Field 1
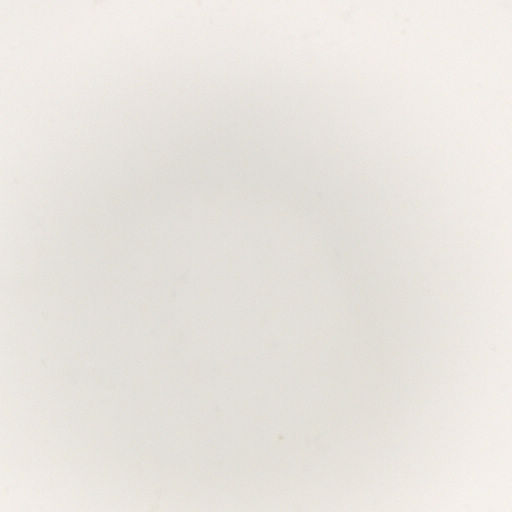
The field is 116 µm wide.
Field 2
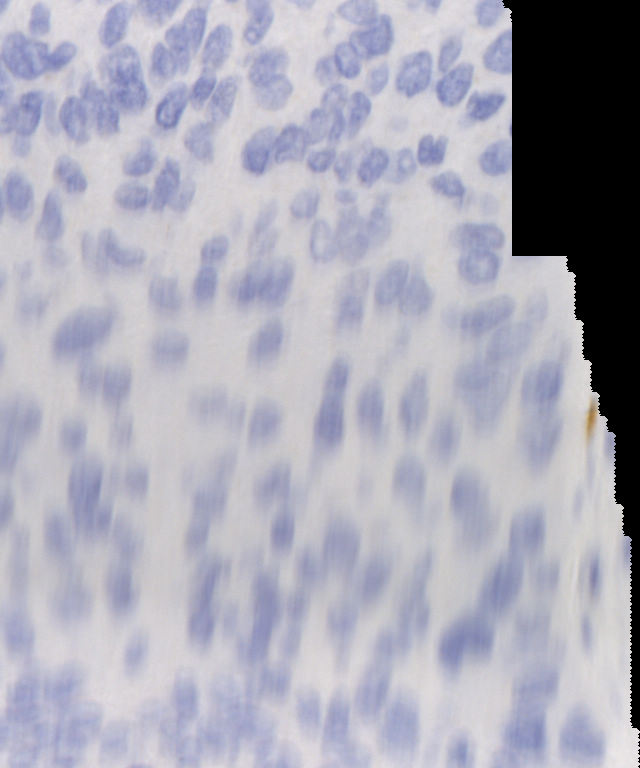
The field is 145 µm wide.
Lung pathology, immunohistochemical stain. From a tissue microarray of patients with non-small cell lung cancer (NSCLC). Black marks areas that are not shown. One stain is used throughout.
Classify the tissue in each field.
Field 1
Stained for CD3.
Background.
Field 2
Tumor.